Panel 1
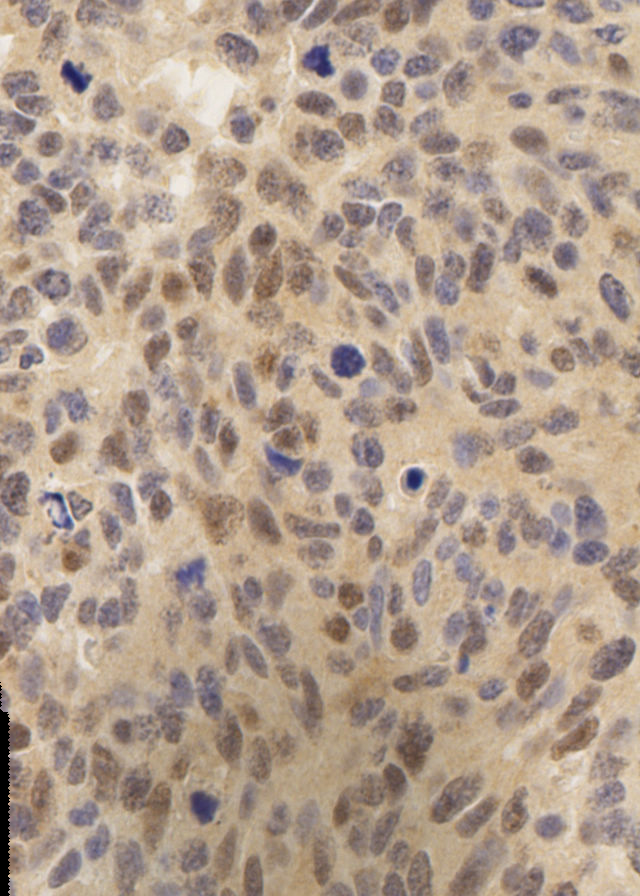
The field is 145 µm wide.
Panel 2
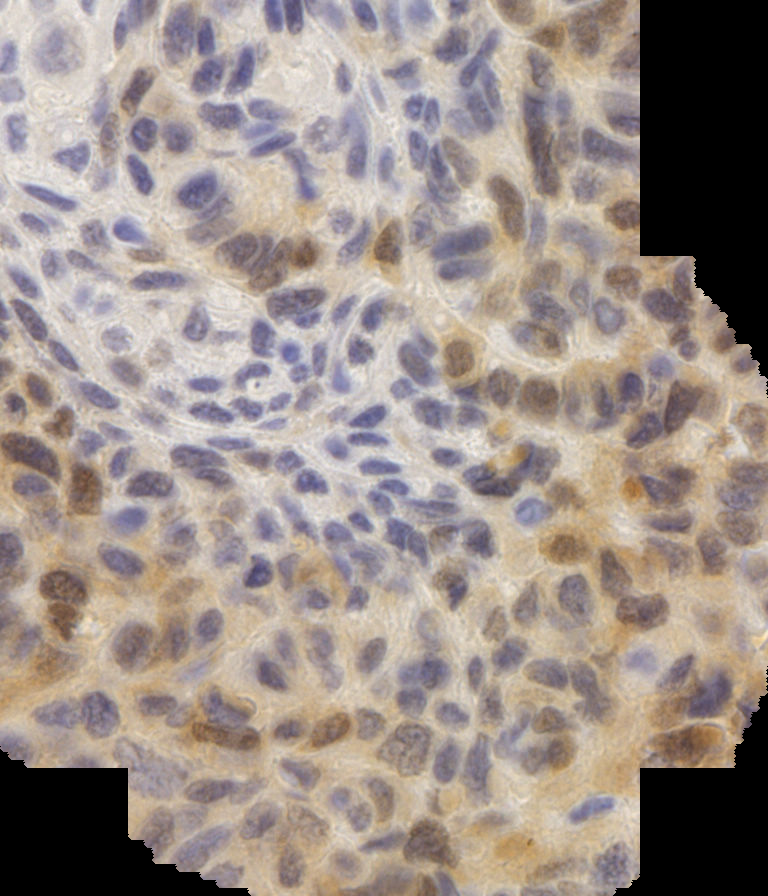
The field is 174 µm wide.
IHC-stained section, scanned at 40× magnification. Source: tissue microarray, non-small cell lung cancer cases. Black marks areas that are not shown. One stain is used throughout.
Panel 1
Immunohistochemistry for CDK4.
Predominantly tumor.
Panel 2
Tissue type: tumor.